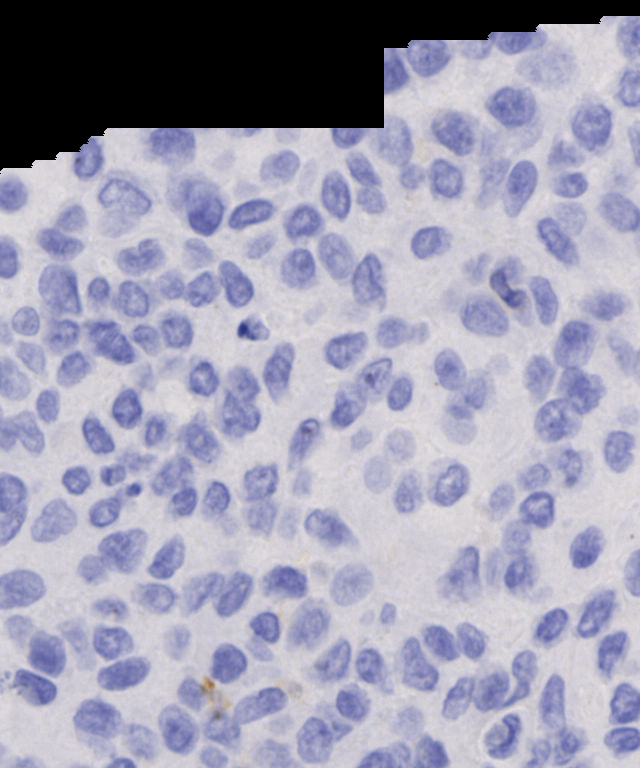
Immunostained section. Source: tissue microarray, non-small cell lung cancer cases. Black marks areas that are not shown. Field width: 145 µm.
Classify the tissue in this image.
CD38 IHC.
Tumor cells.